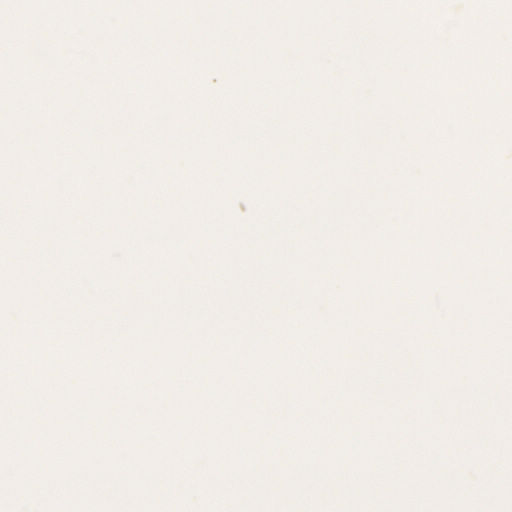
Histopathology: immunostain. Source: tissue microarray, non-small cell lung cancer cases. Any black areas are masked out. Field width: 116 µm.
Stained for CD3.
Tissue type: background.